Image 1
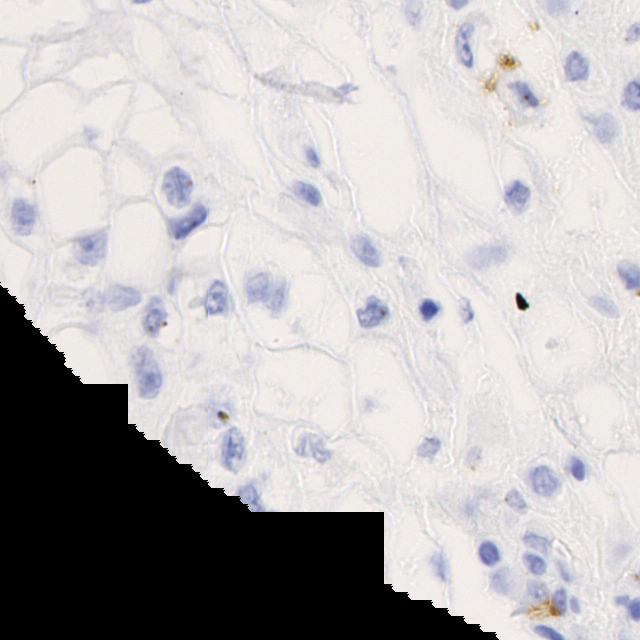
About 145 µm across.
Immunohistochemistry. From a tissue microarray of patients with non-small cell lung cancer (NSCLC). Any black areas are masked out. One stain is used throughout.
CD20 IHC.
{"tissue": "tumor"}
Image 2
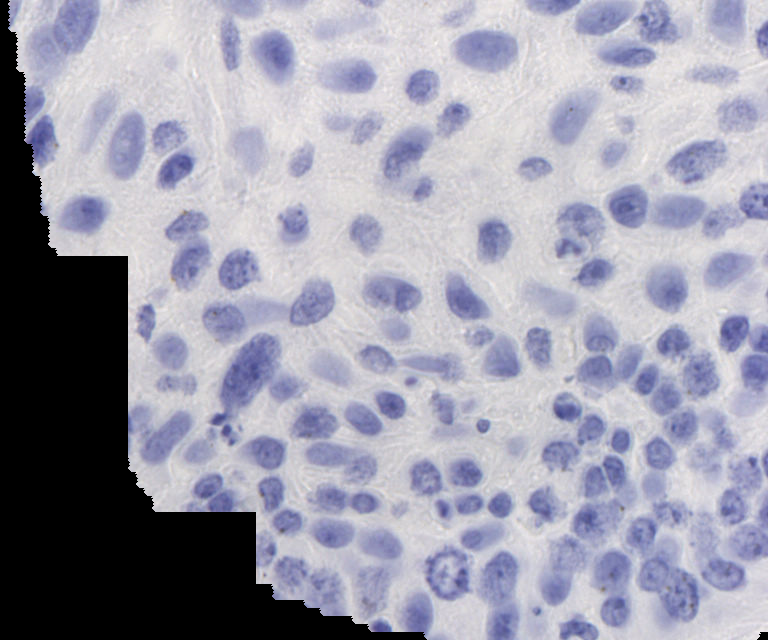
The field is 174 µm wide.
{"tissue": "tumor"}